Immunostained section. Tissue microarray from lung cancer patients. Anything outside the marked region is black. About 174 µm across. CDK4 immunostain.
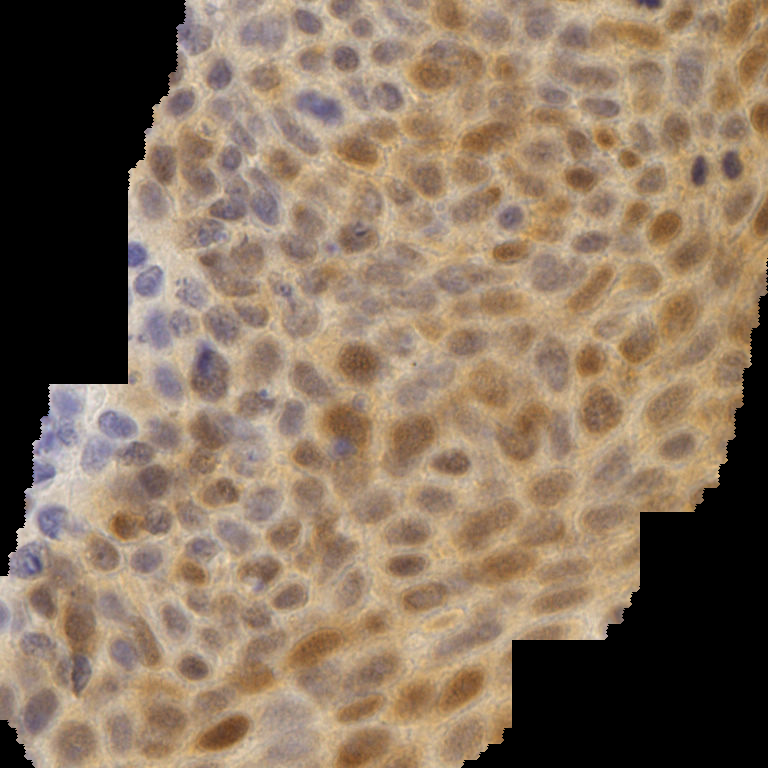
The region was marked as tumor cells.